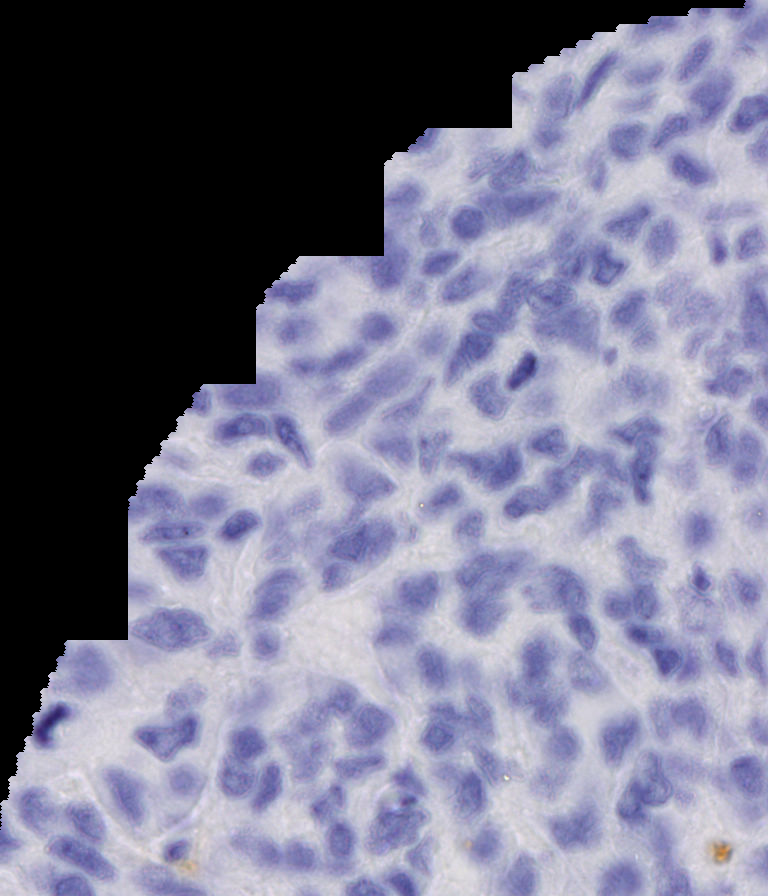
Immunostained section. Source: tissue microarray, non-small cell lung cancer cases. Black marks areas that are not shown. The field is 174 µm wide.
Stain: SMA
Tissue: tumor